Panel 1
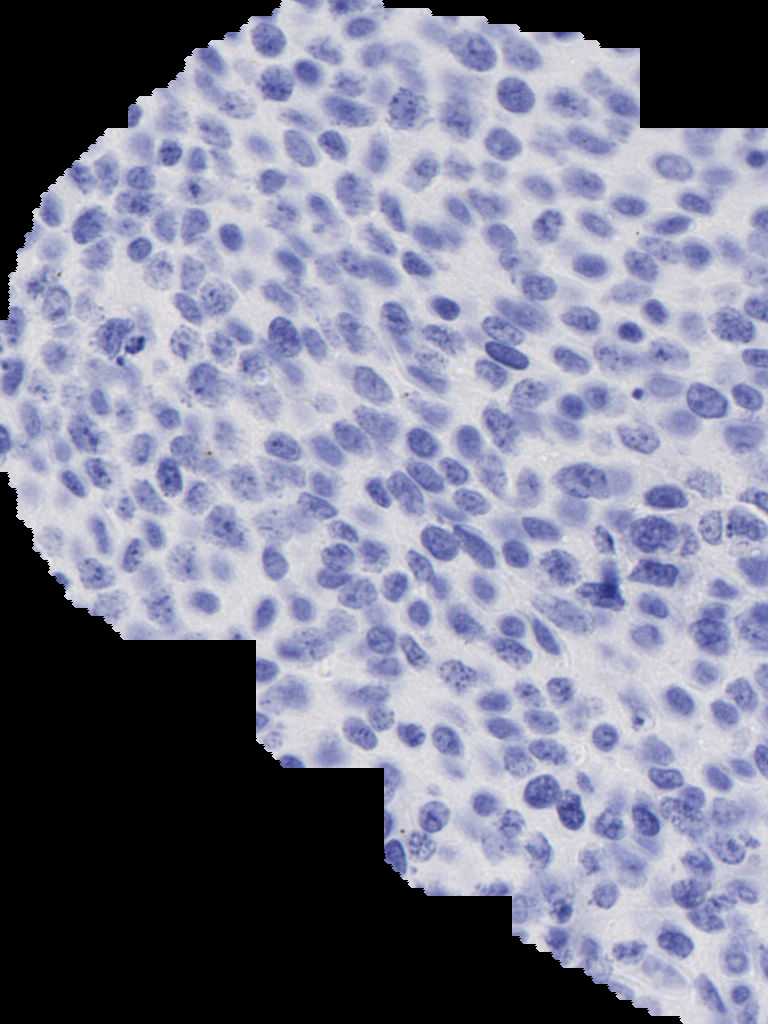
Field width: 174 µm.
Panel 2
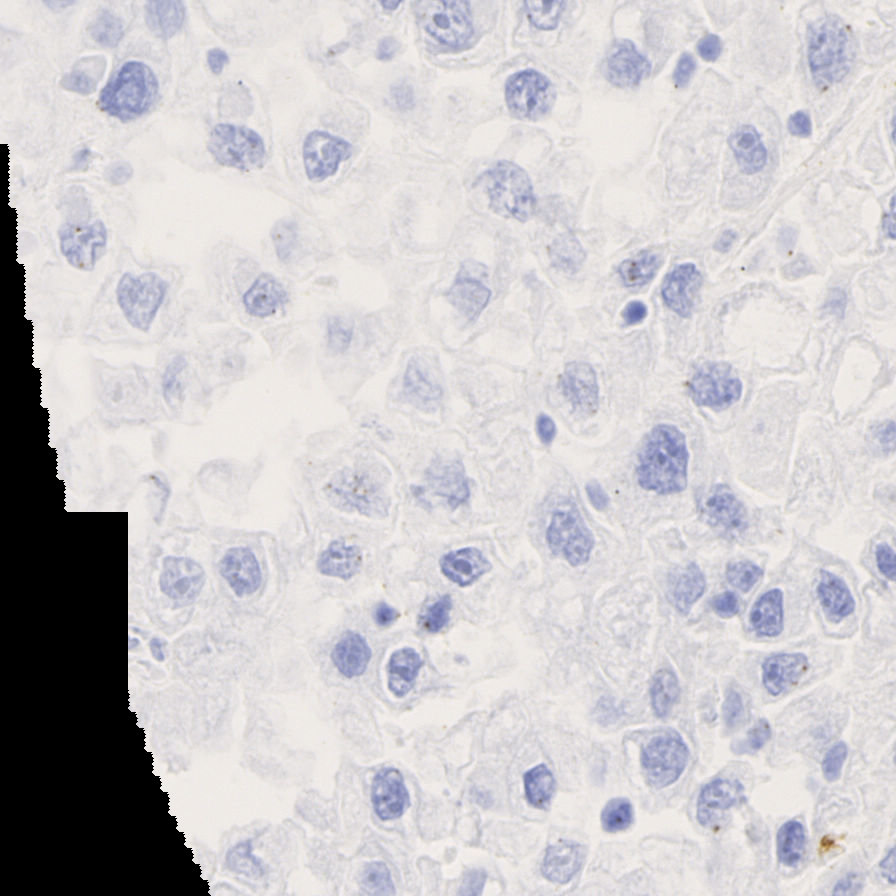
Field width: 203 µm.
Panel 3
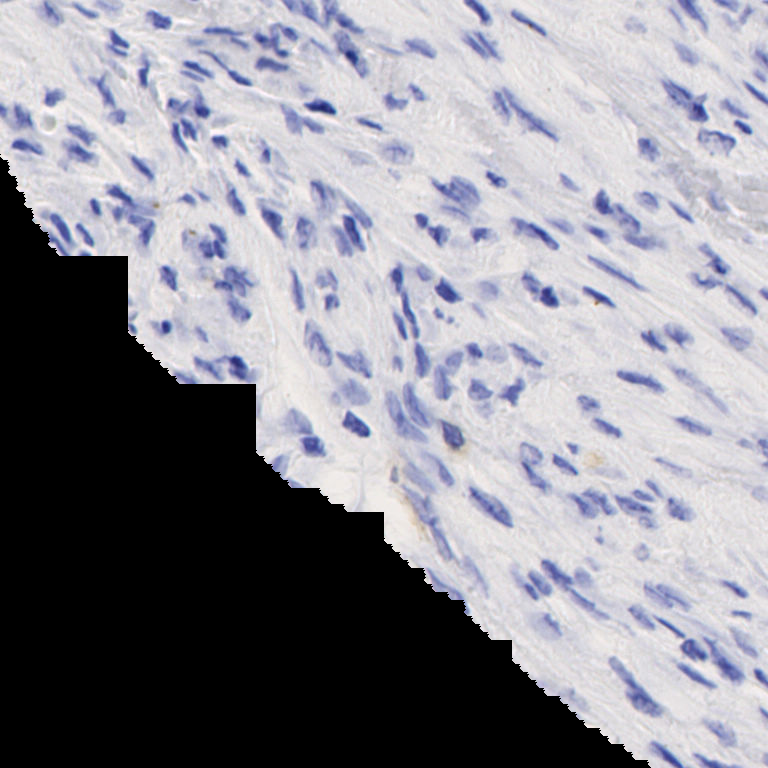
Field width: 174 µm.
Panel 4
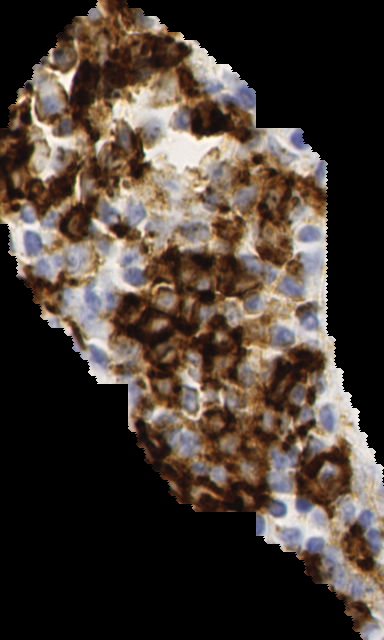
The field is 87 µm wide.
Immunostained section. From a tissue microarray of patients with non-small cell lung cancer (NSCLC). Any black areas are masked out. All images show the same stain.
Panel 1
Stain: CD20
Tissue: tumor
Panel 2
Tissue: tumor
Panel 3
Tissue: stroma
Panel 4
Tissue: immune cells